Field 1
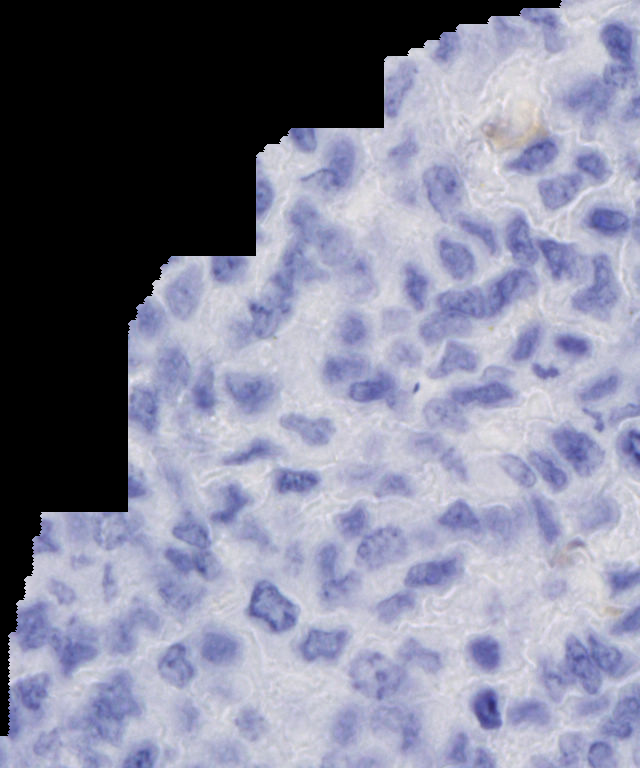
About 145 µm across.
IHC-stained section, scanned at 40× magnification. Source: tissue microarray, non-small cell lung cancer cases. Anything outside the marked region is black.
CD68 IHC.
Tissue type: tumor cells.
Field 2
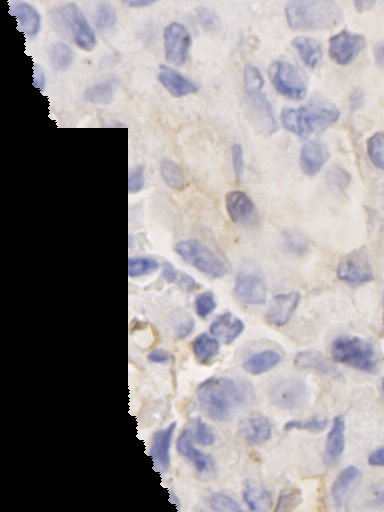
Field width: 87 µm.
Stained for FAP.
Tissue type: tumor cells.